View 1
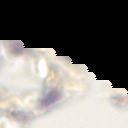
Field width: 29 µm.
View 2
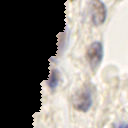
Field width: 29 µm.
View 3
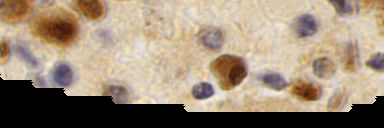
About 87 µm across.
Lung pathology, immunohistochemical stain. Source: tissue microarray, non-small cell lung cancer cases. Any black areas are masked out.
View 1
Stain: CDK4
Tissue: alveoli
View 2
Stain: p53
Tissue: alveoli
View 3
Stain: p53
Tissue: tumor